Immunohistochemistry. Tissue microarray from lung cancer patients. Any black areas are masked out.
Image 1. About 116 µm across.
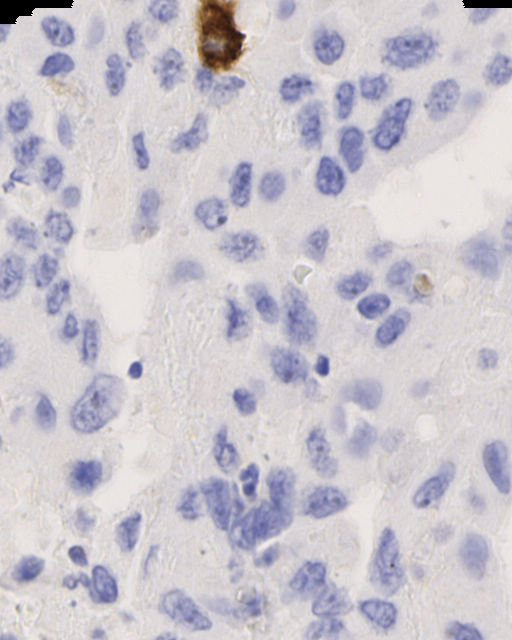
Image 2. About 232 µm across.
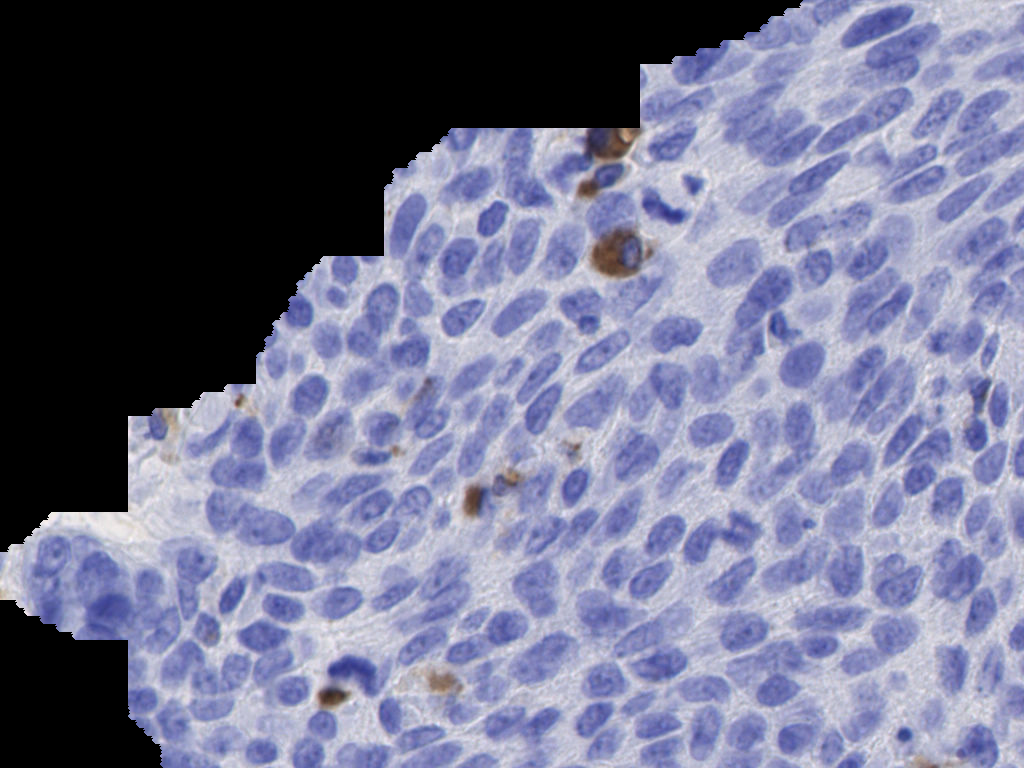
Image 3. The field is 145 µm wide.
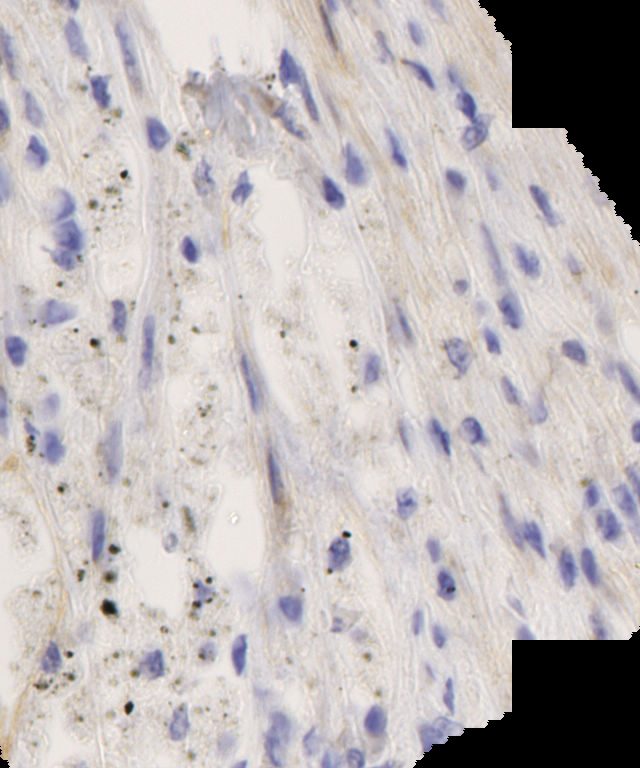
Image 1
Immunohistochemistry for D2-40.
The region was marked as tumor cells.
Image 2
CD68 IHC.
Tumor cells.
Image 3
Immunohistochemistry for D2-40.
The region was marked as stromal tissue.